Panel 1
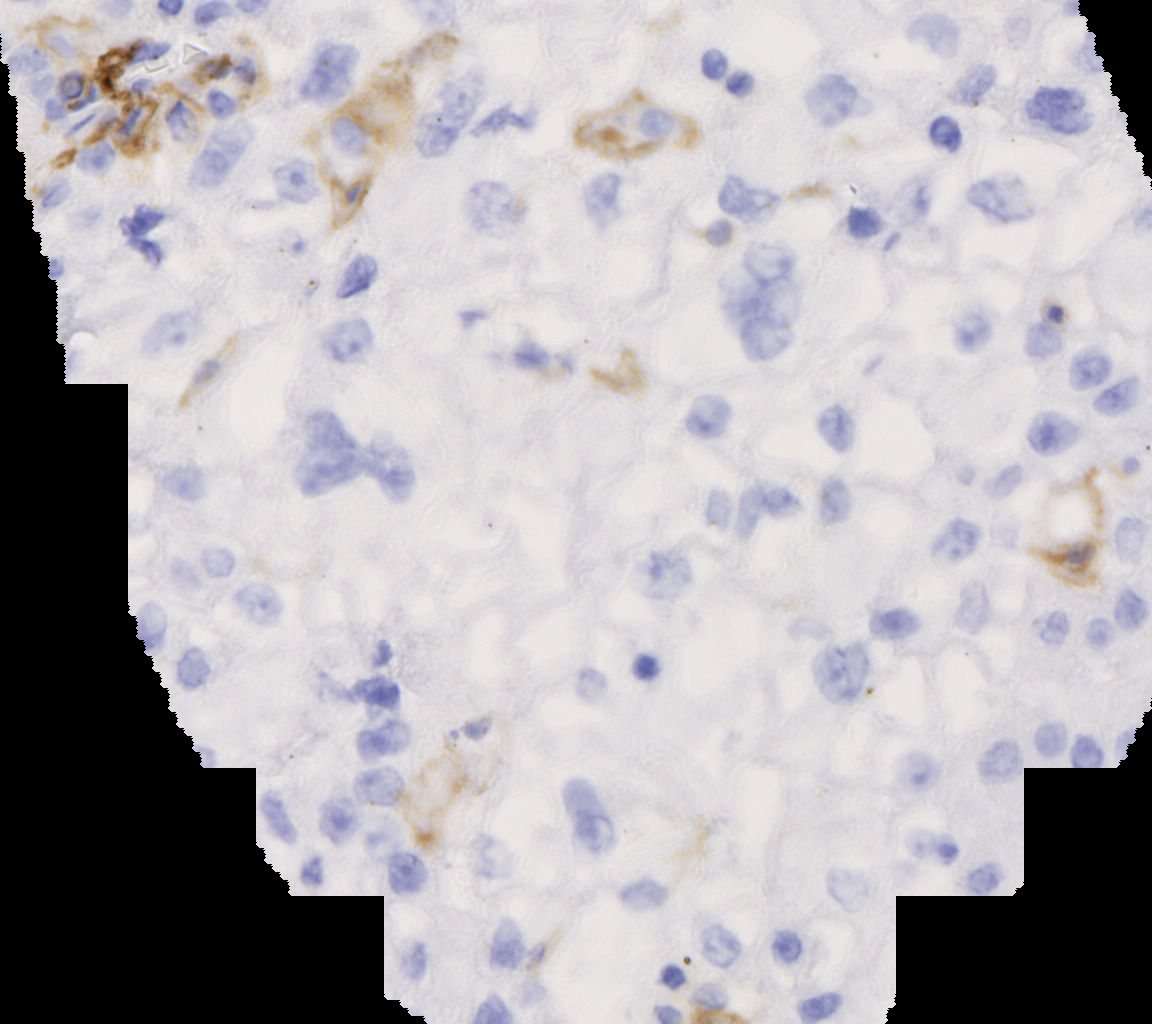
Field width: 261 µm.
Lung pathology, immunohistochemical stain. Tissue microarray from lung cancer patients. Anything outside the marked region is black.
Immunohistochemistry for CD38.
Predominantly tumor tissue.
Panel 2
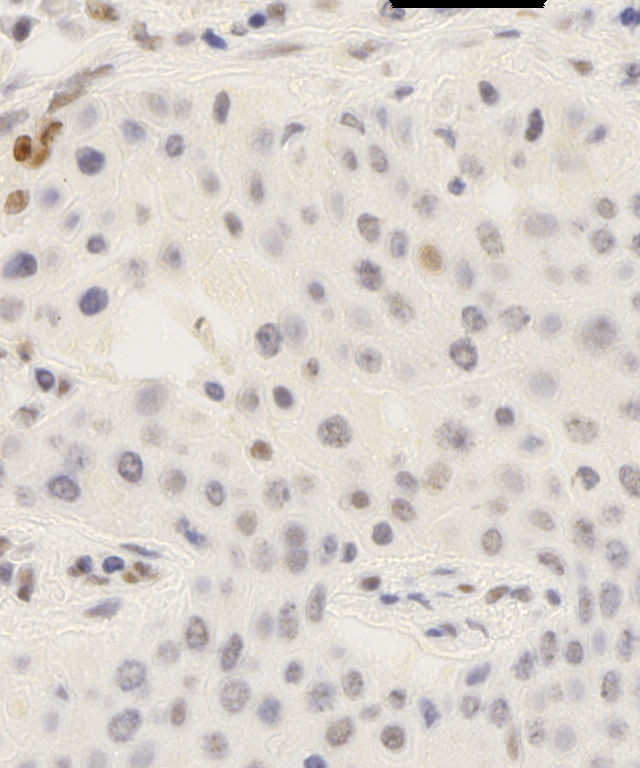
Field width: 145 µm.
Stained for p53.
The field consists mainly of tumor tissue.
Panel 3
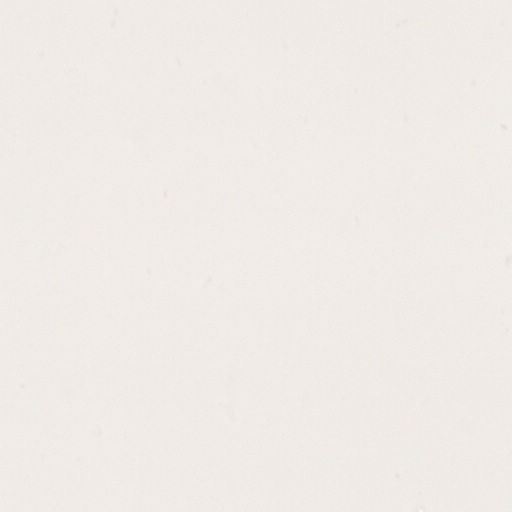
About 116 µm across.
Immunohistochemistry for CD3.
Background.
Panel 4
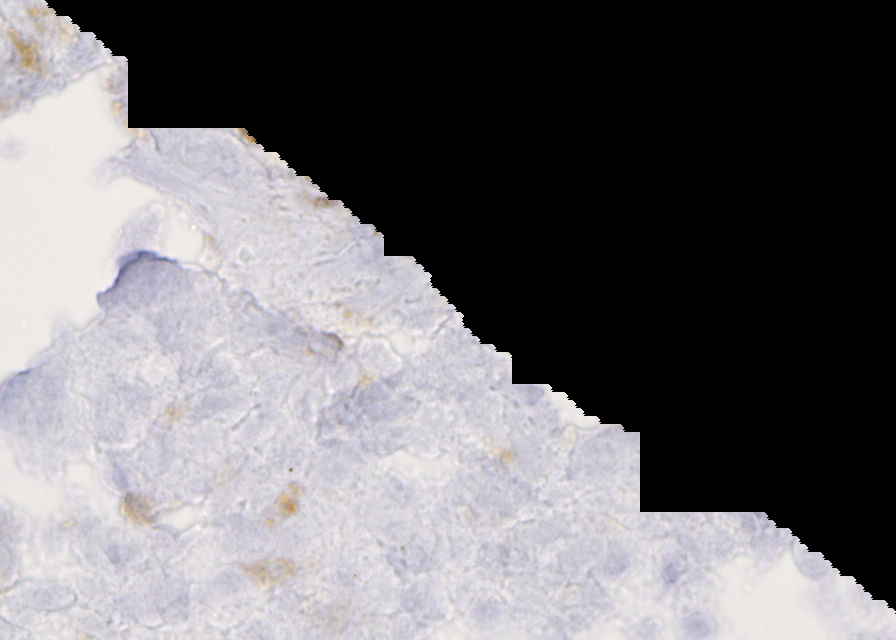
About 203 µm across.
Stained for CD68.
This field shows necrosis.